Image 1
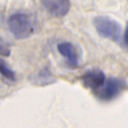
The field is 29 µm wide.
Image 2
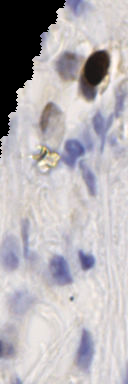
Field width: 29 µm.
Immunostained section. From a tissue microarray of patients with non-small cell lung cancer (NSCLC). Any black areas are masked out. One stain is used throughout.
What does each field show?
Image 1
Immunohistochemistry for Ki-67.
Alveoli.
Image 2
Stromal tissue.